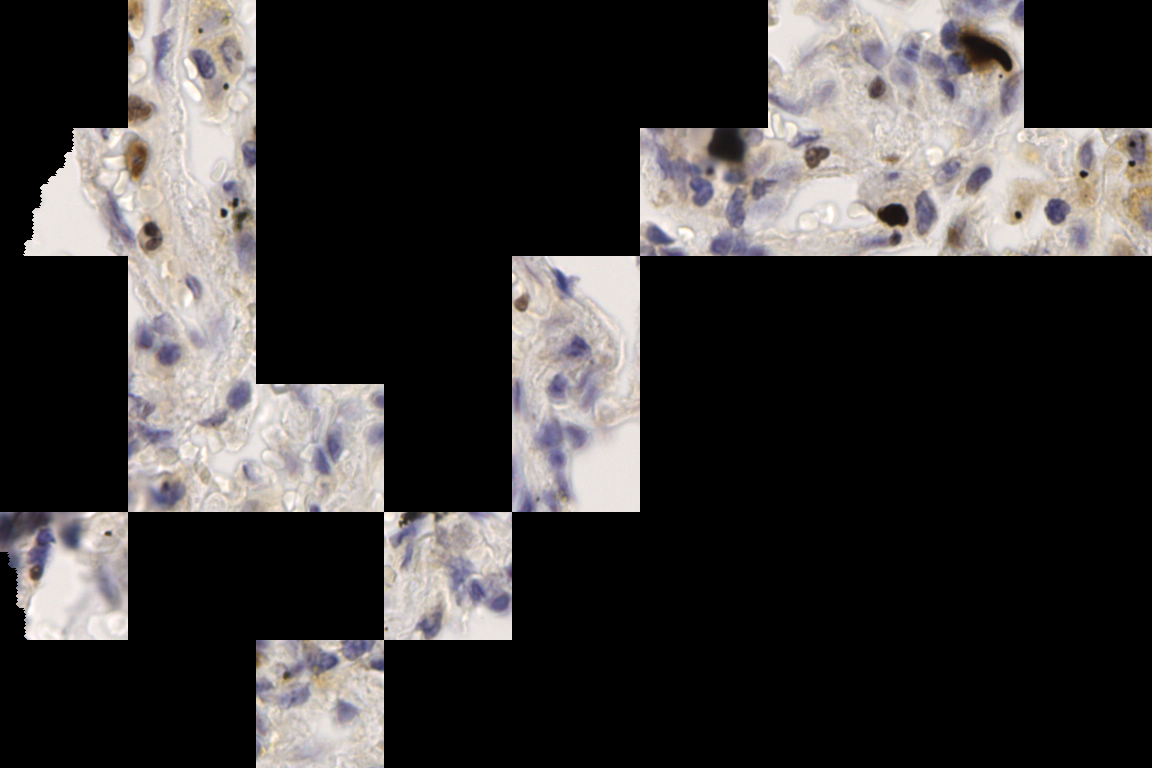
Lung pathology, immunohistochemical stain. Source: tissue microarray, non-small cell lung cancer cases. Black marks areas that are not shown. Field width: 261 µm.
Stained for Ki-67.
{"tissue": "alveoli"}